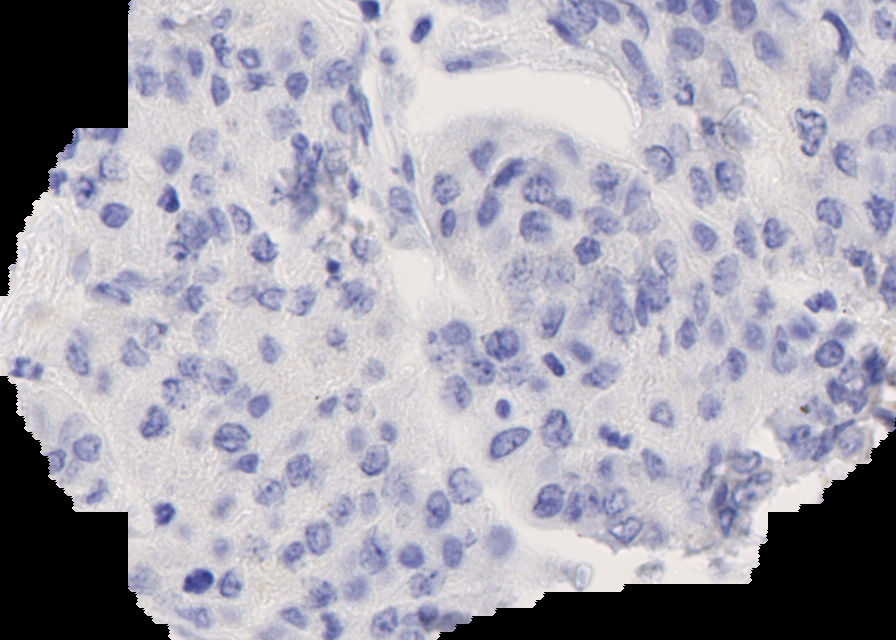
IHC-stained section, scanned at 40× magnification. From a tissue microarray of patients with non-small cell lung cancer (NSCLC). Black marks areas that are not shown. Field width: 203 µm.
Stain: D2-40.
Tissue type: tumor tissue.